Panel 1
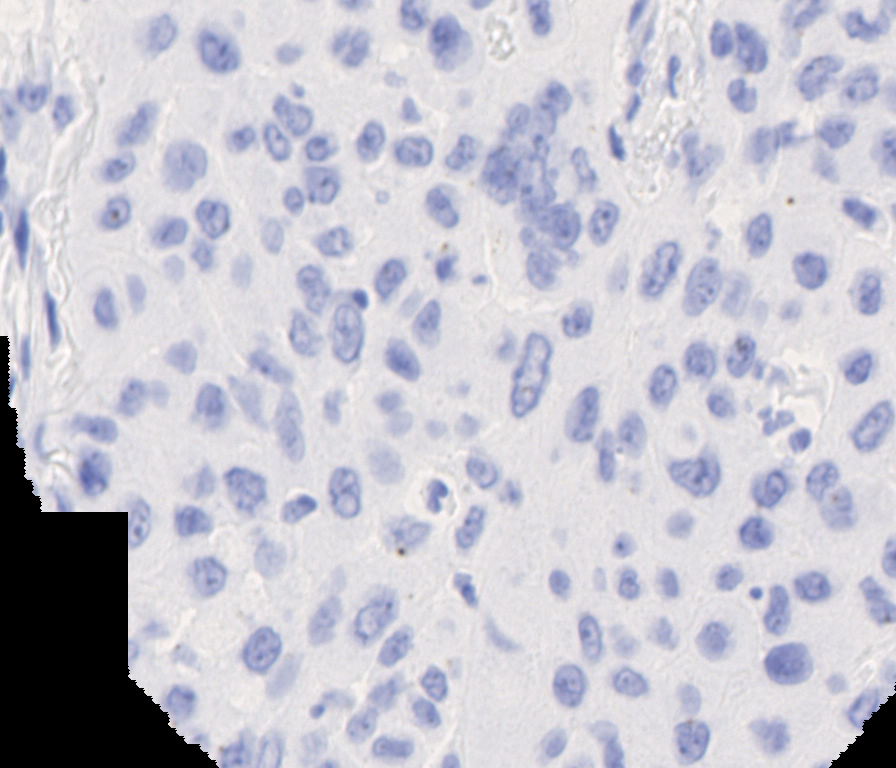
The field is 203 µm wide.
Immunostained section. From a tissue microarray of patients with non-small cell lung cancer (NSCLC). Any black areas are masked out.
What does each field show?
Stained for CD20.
Tumor cells.
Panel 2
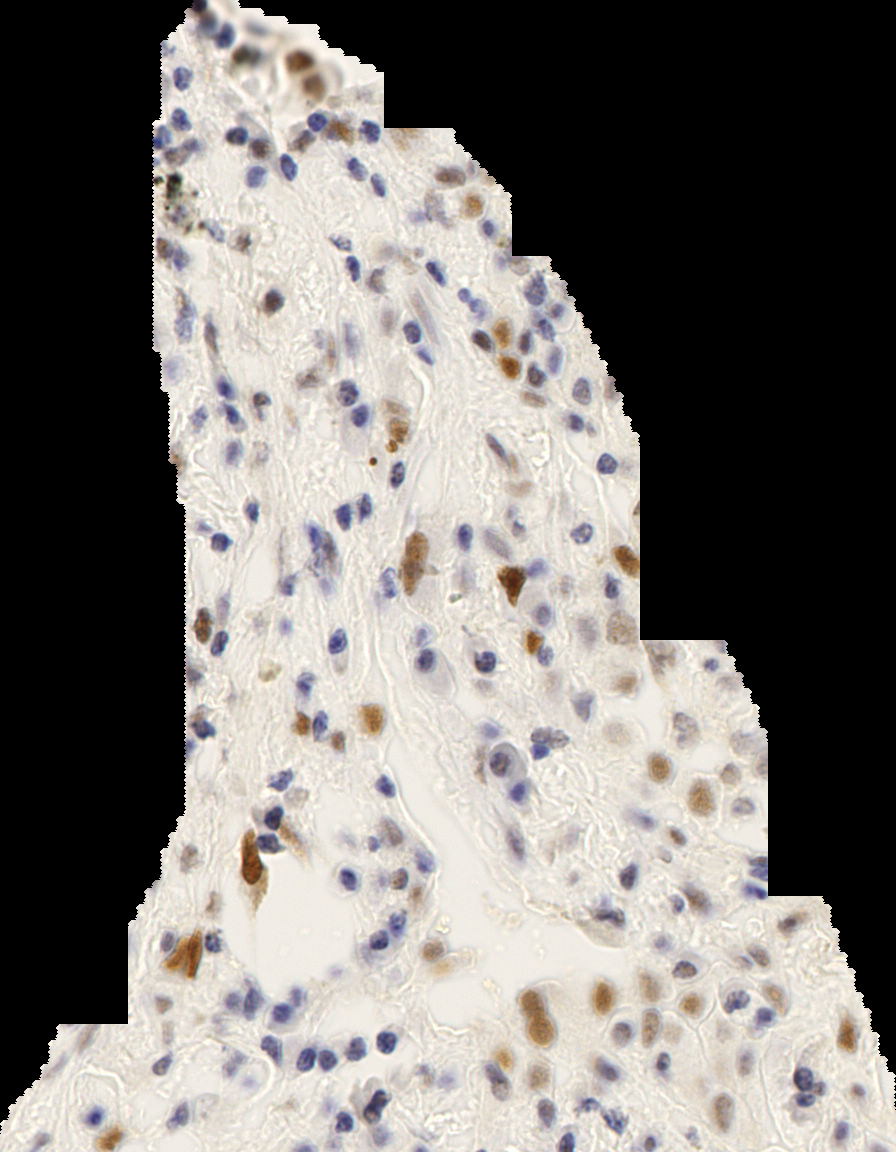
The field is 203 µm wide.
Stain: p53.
Stroma.
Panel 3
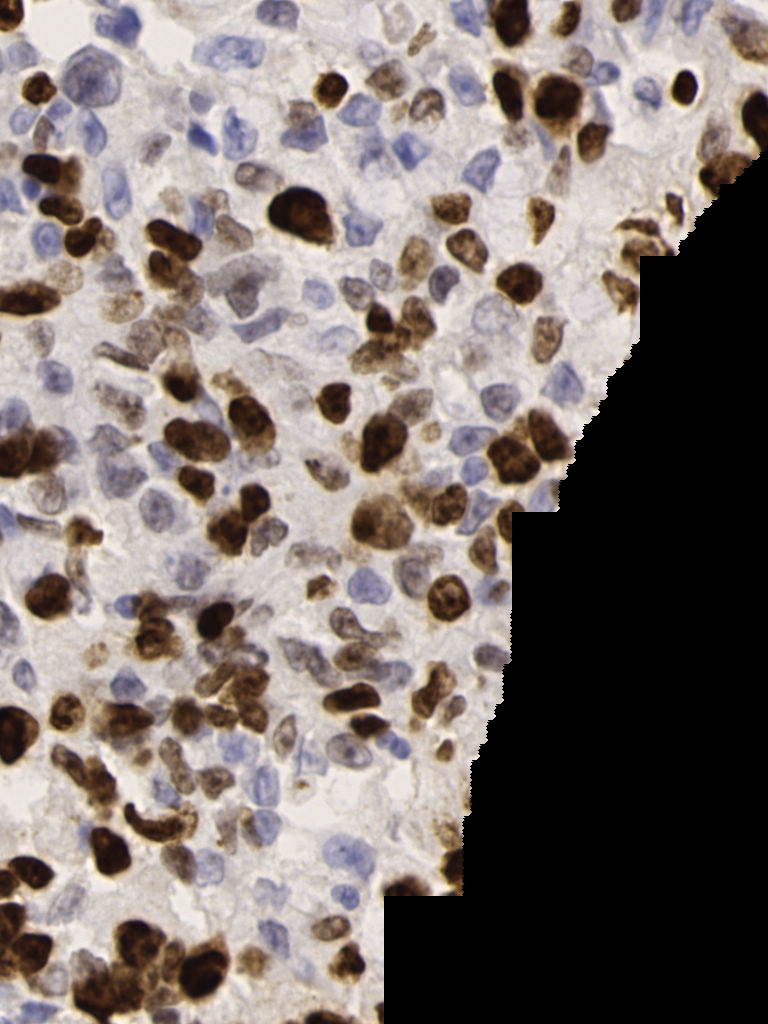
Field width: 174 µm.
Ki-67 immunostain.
Tumor cells.